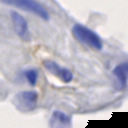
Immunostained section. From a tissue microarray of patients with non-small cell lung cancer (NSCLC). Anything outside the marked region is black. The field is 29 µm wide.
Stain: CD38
Tissue: alveoli